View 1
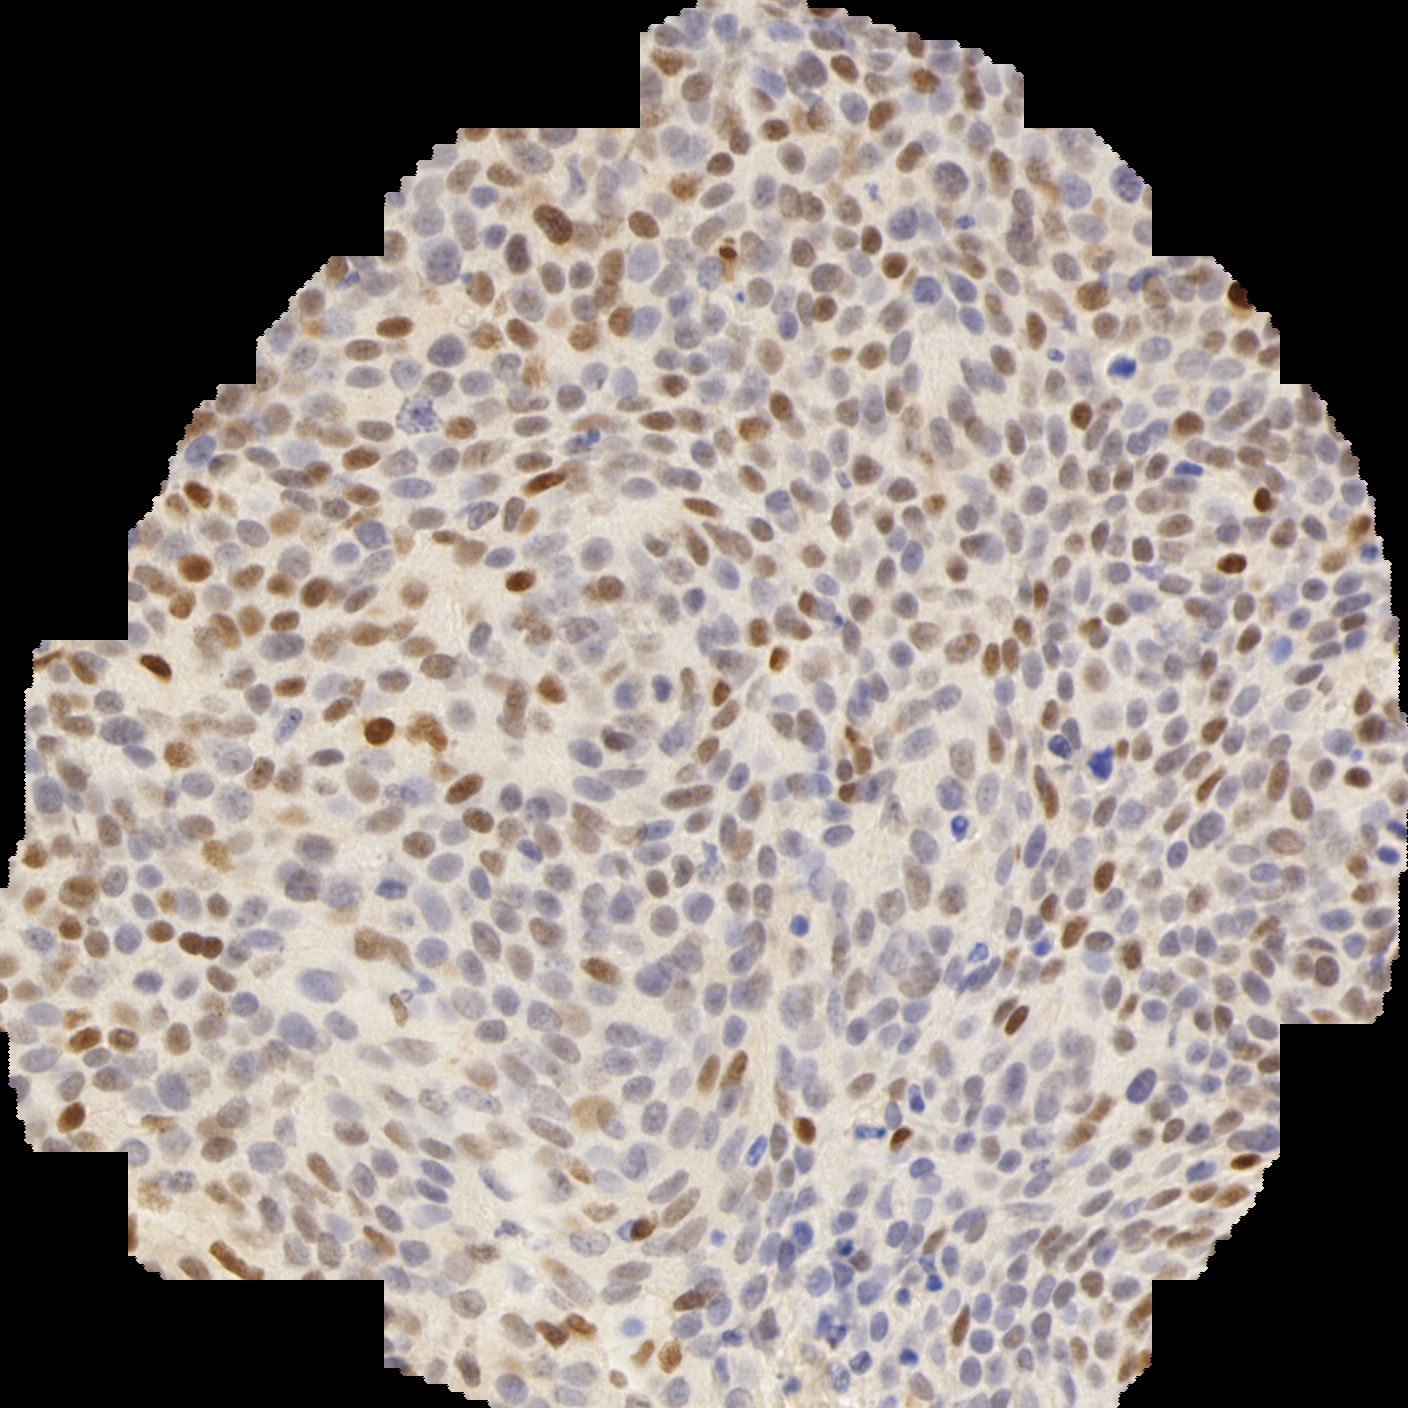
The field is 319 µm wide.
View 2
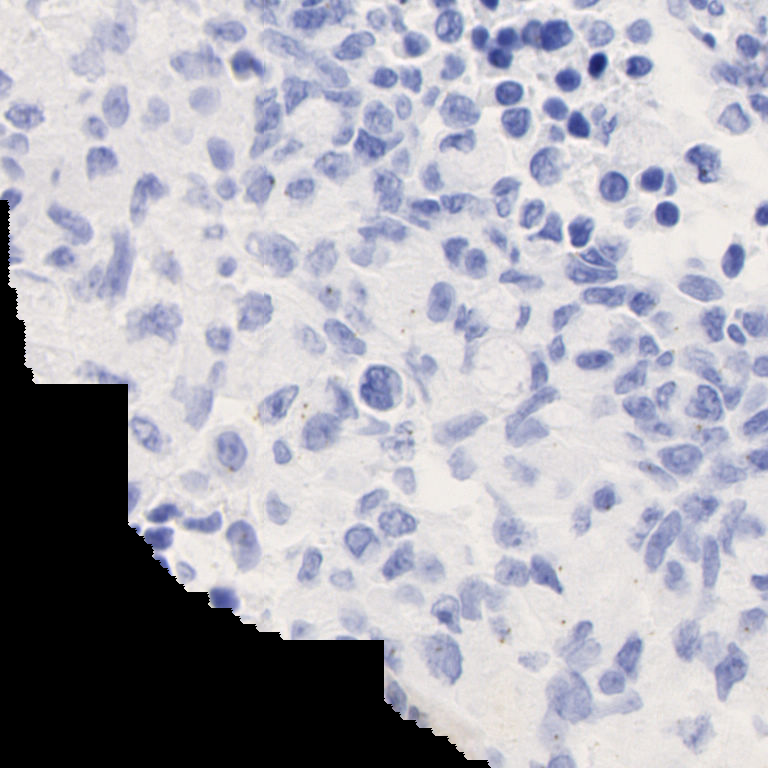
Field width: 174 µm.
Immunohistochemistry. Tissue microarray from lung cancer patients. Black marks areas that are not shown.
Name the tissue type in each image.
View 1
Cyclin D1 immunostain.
Tumor cells.
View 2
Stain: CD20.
Tumor cells.